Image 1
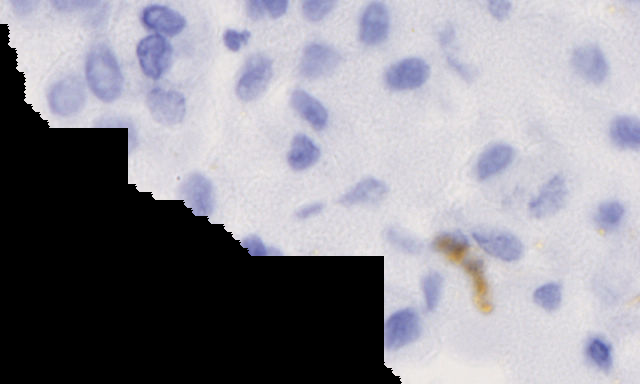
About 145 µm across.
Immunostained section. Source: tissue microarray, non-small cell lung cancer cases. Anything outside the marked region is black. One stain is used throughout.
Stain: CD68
Tissue: tumor
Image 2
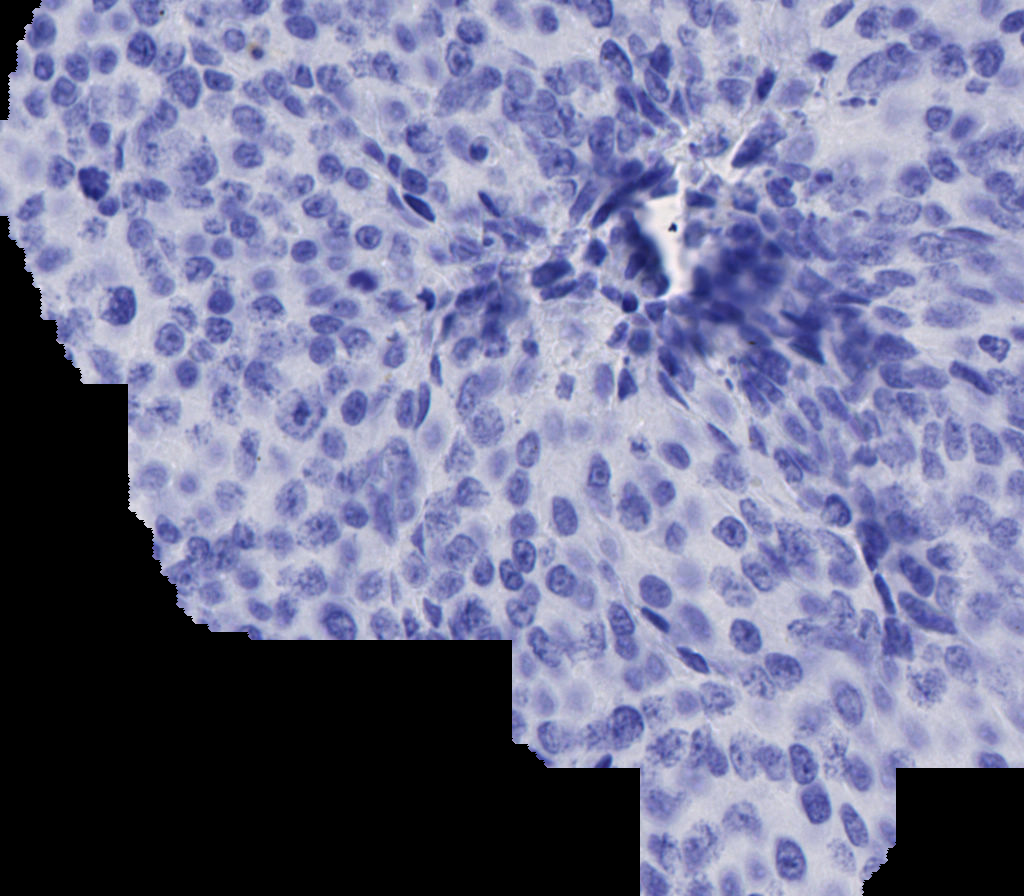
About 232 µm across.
Tissue: tumor